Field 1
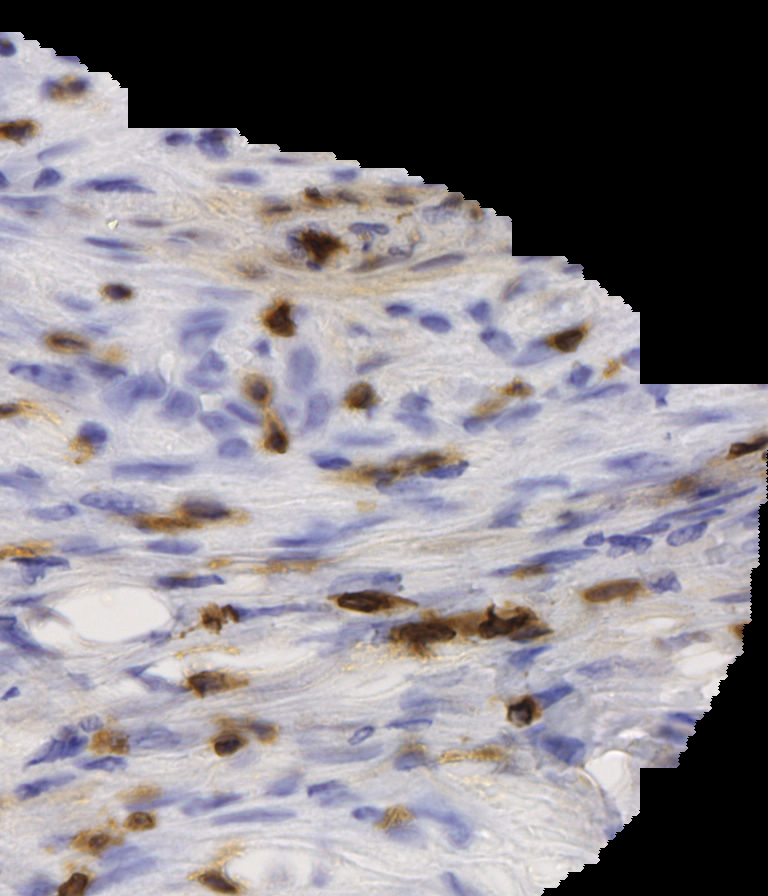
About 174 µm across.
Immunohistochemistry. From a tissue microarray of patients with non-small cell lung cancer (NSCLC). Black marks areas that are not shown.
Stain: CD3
Tissue: stroma
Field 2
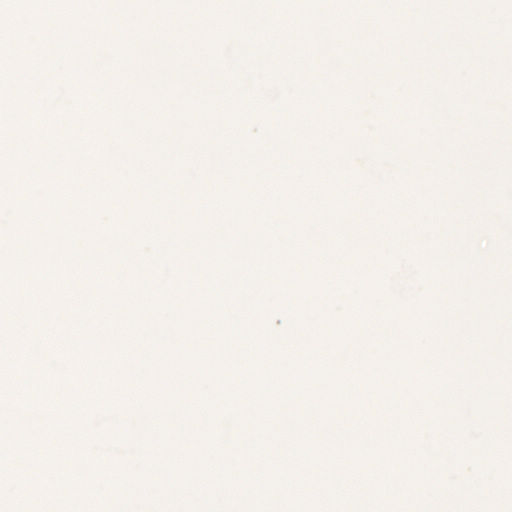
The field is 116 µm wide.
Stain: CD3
Tissue: background